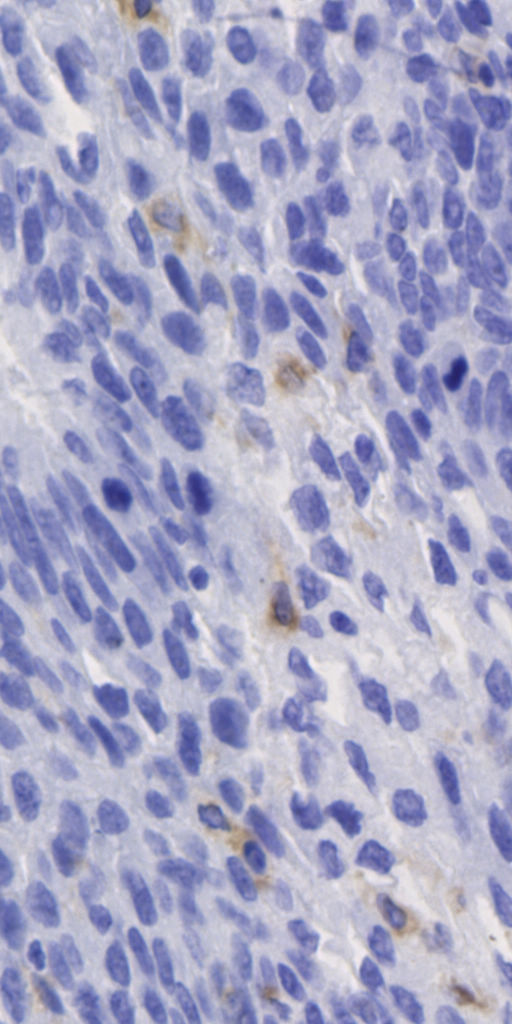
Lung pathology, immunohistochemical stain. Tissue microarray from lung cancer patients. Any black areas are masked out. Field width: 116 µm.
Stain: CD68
Tissue: tumor